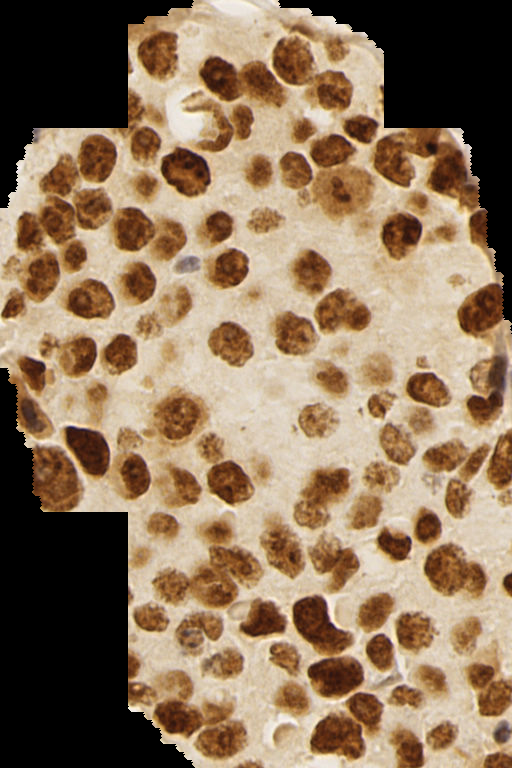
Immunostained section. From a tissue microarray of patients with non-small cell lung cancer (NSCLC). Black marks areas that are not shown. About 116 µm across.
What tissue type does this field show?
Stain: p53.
Tumor.